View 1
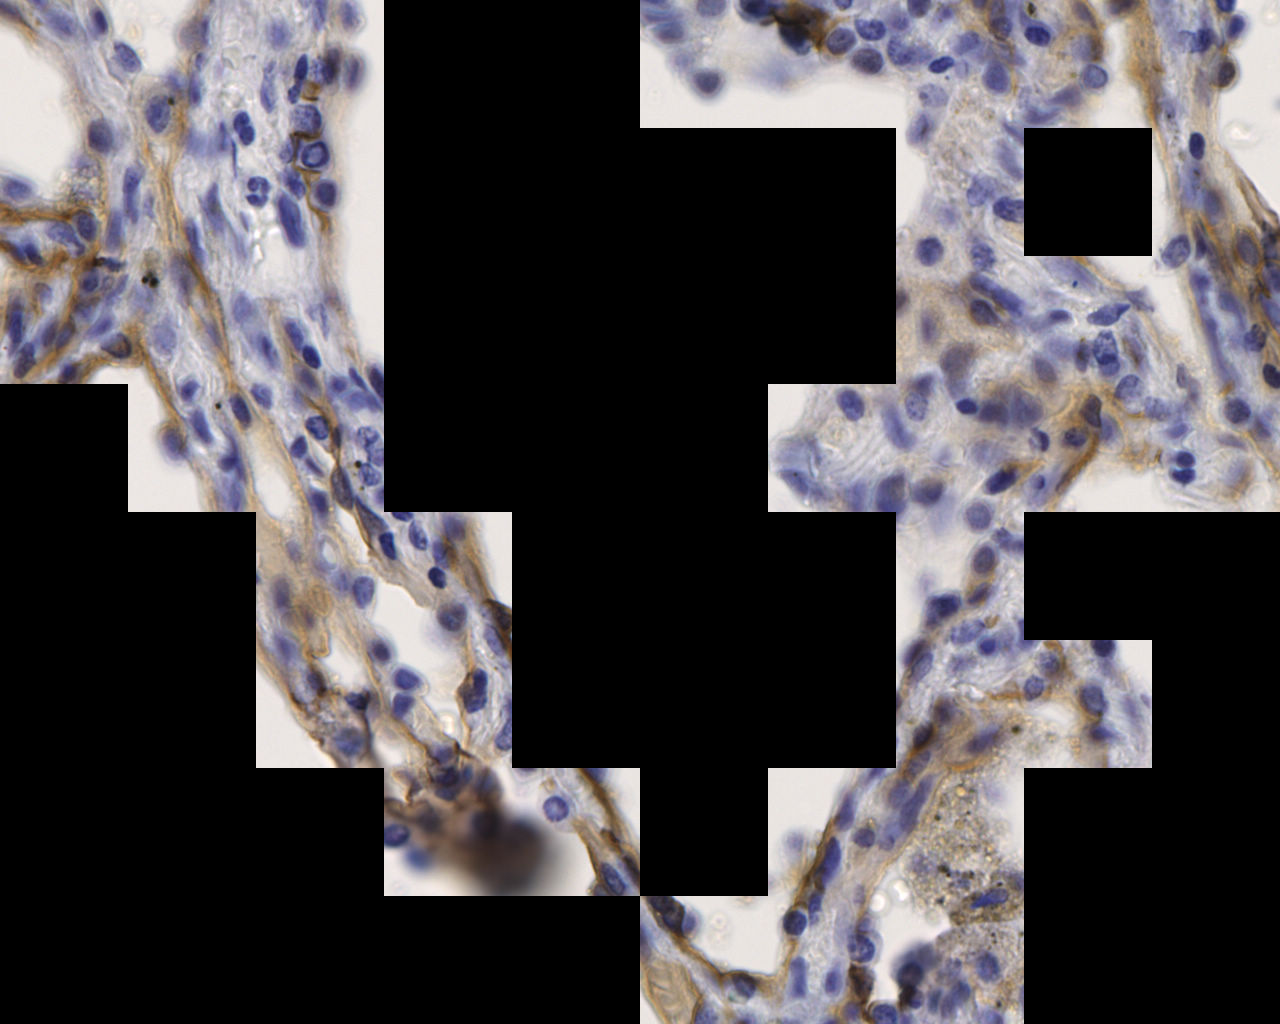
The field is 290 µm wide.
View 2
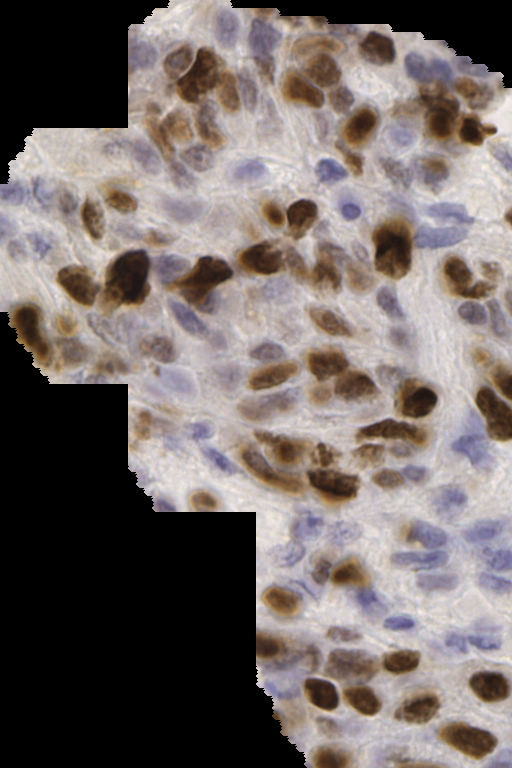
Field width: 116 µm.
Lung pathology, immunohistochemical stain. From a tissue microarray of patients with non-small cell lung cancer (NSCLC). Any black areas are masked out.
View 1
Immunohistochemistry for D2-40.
Predominantly alveolar tissue.
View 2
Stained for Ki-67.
The region was marked as tumor cells.